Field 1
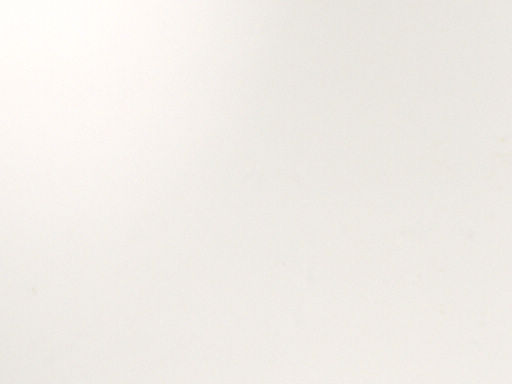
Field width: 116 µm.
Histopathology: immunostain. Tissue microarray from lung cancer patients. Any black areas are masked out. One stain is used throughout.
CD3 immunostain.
Background.
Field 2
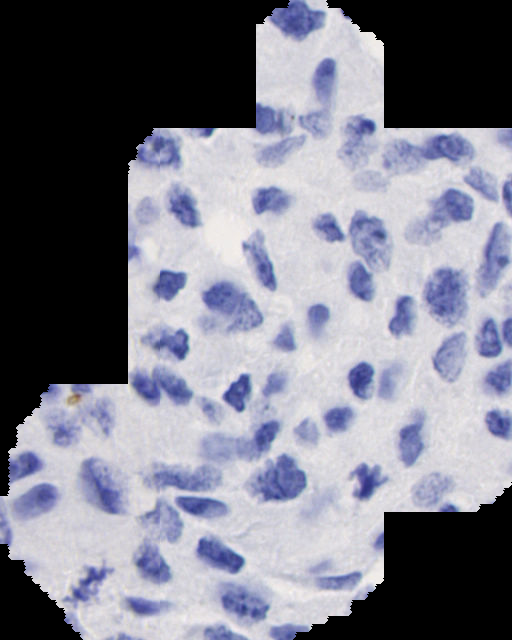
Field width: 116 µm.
The region was marked as tumor tissue.
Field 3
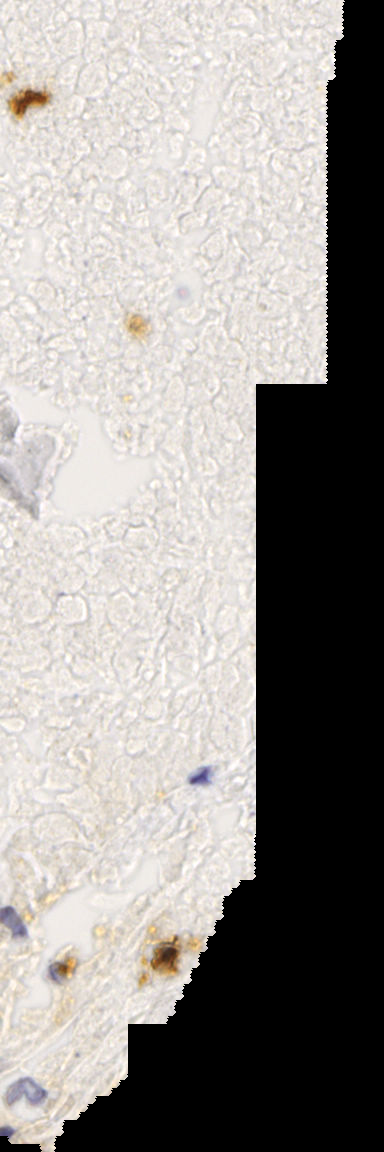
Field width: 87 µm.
This field shows necrotic tissue.
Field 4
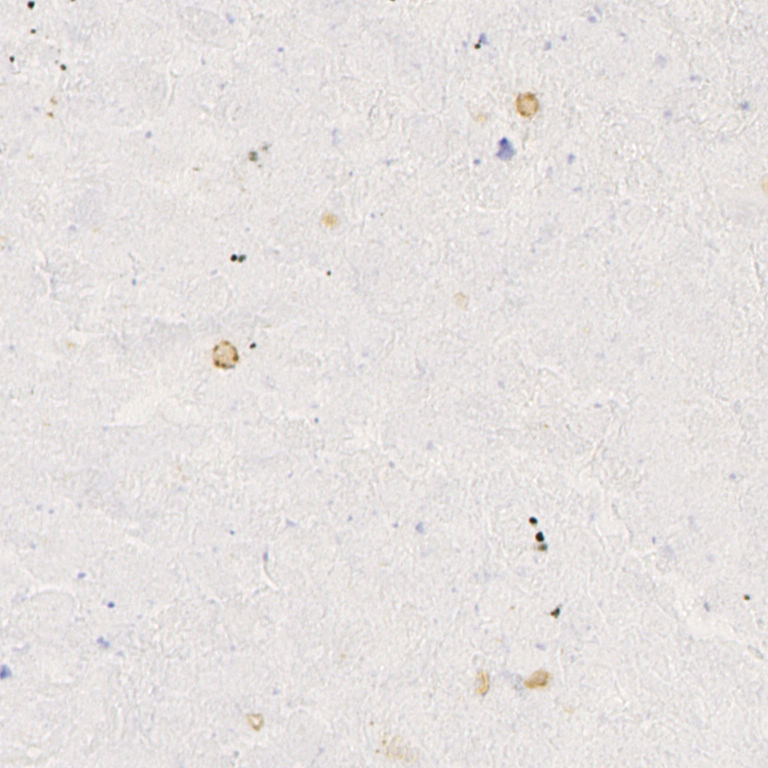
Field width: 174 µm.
Predominantly necrotic tissue.
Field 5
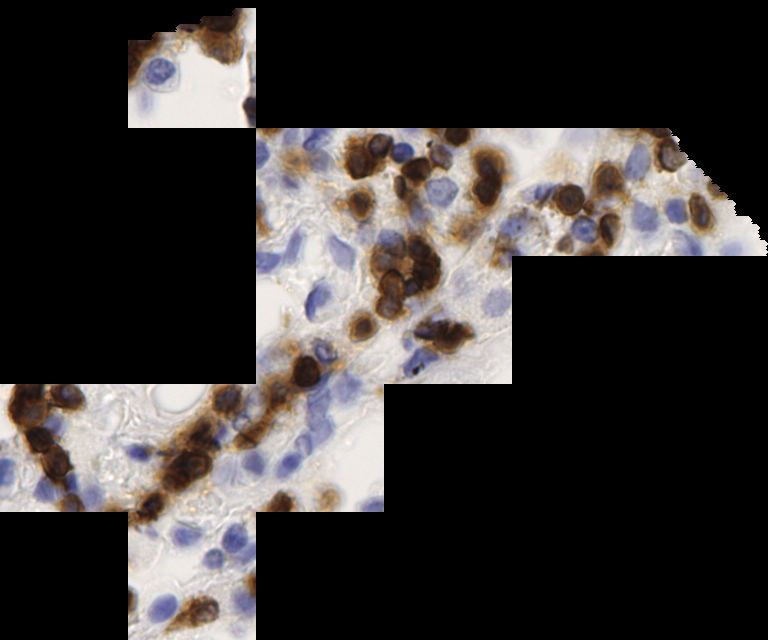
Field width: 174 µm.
This field shows alveoli.
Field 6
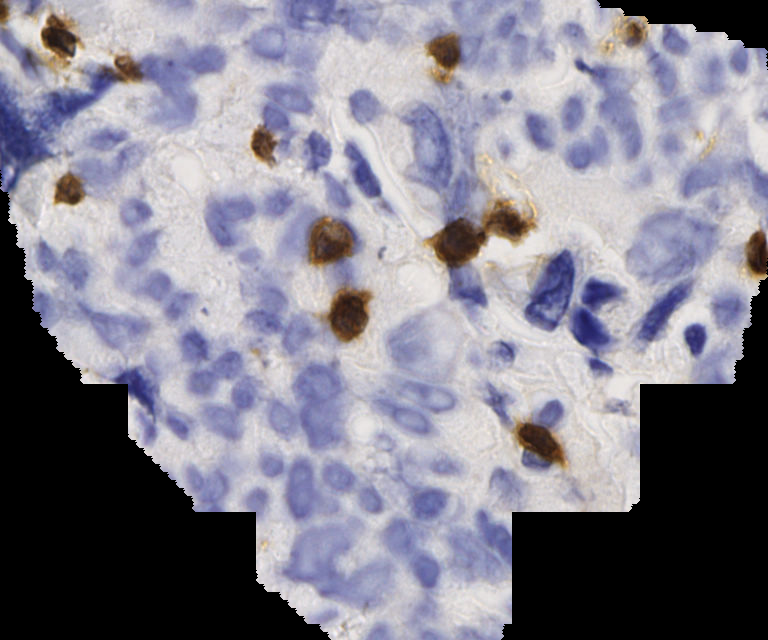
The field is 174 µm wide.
The field consists mainly of tumor tissue.